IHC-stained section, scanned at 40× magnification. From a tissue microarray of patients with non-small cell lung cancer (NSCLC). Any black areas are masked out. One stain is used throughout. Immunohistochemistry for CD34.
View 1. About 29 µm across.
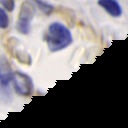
The field consists mainly of alveolar tissue.
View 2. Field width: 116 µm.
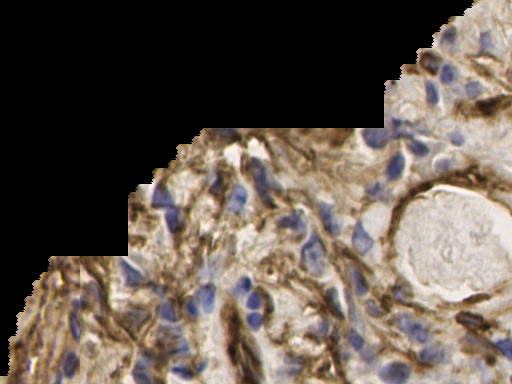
Stroma.